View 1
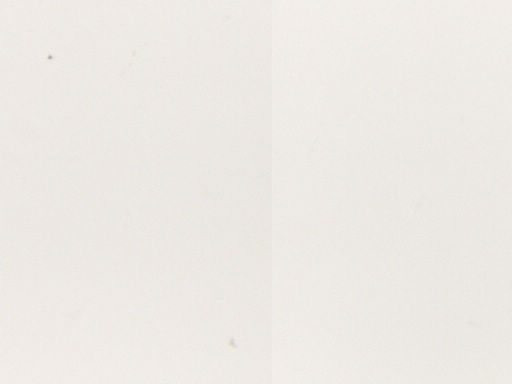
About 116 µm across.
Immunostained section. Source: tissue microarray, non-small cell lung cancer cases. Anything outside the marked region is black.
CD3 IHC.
{"tissue": "background"}
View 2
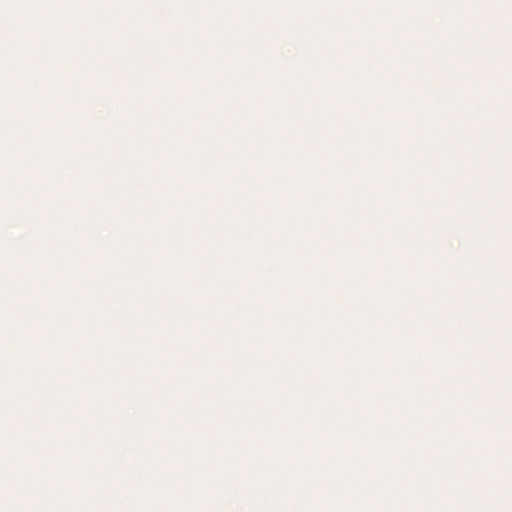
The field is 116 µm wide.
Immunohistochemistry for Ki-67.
{"tissue": "background"}